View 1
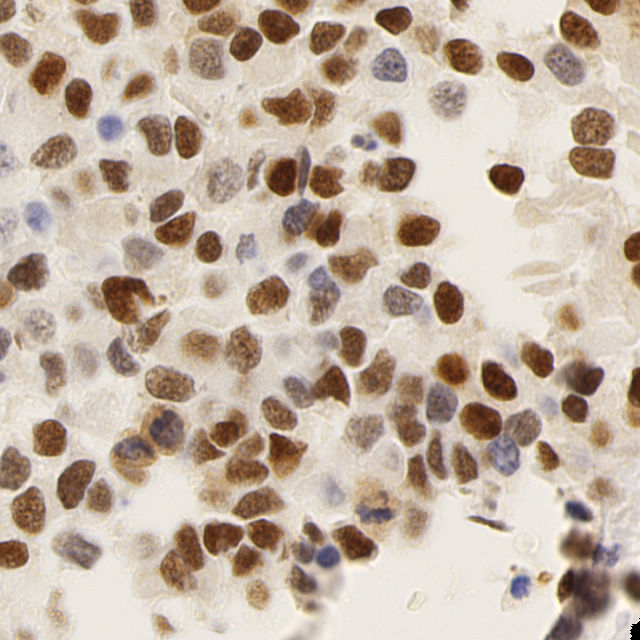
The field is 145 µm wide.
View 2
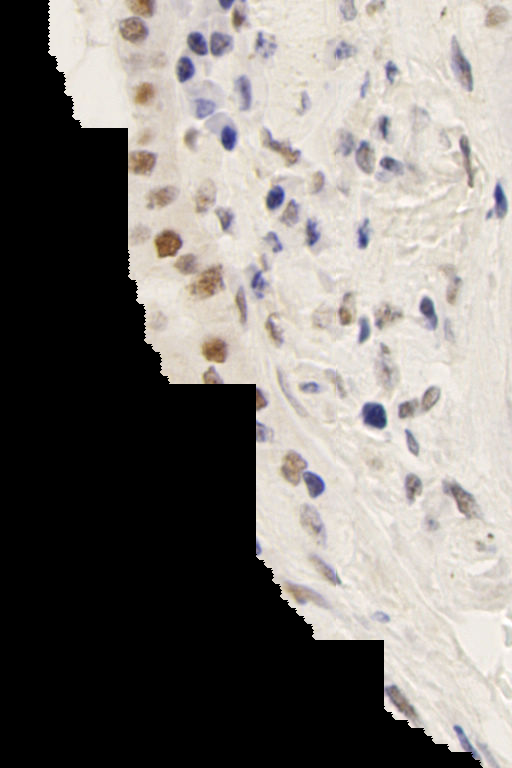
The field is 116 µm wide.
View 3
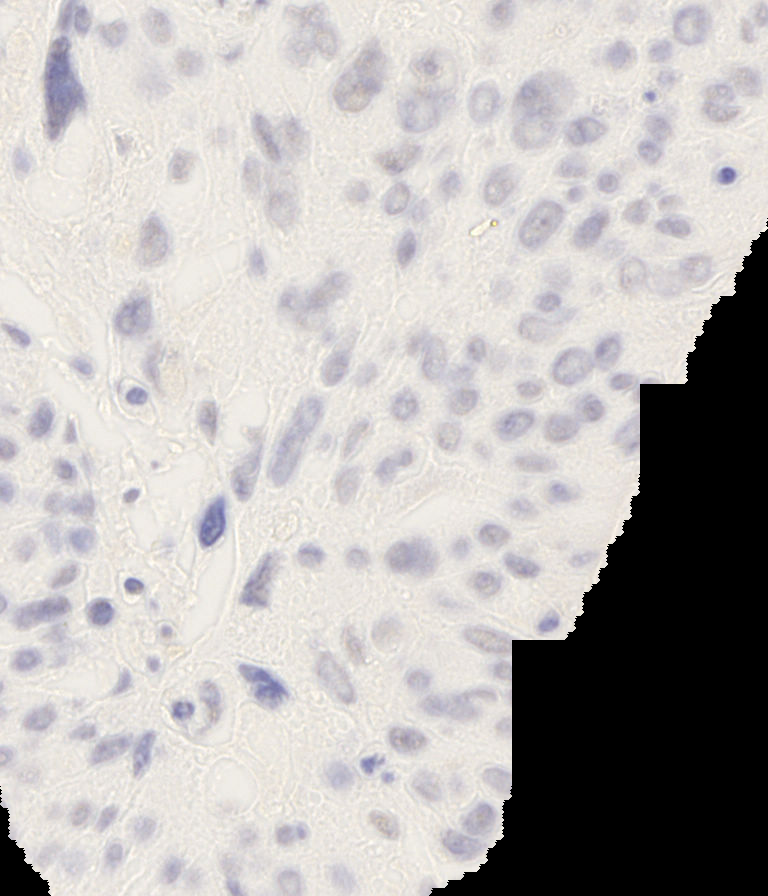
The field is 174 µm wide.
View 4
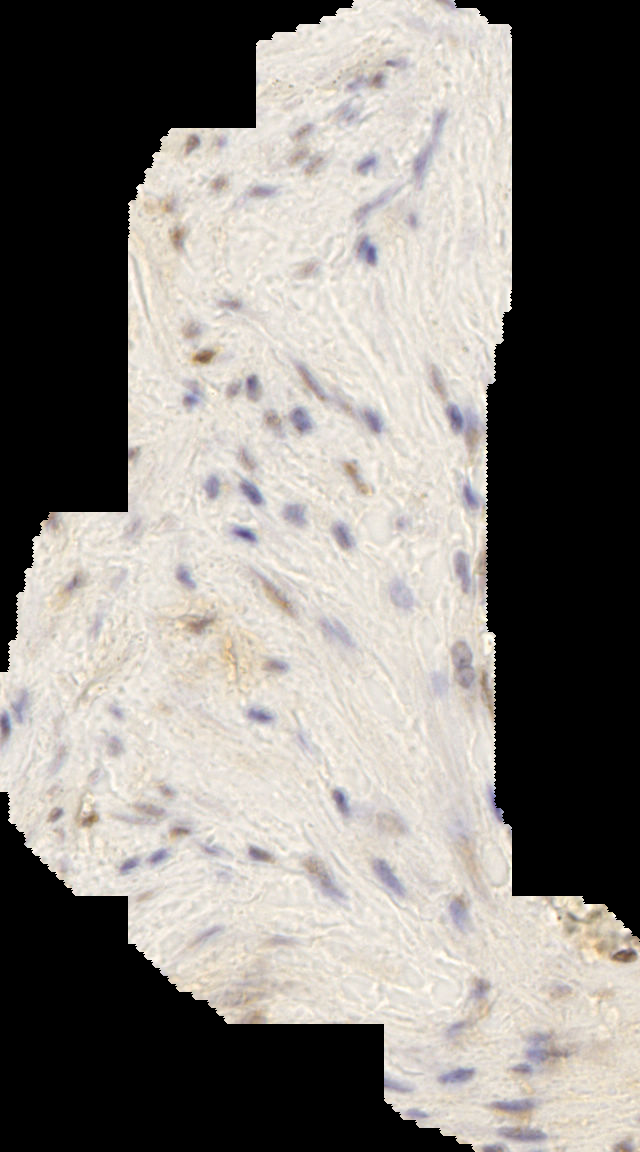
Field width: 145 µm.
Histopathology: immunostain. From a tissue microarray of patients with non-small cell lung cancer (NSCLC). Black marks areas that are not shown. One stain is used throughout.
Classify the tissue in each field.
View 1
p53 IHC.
Tumor tissue.
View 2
Stroma.
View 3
Tumor tissue.
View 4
Stroma.